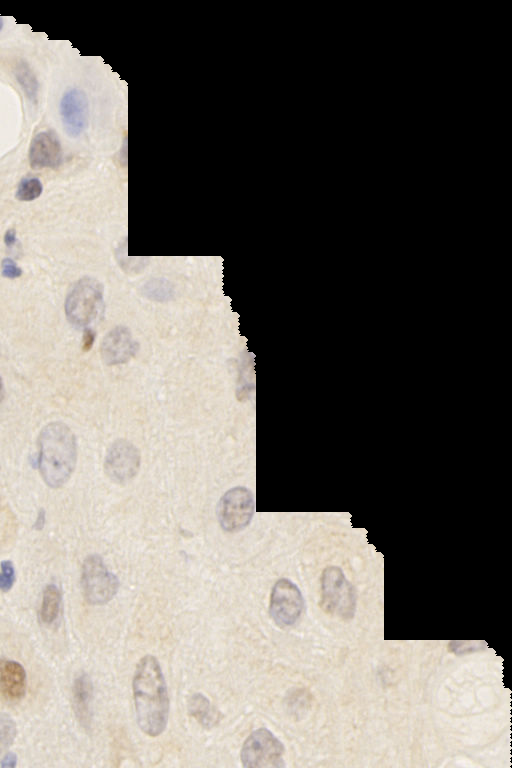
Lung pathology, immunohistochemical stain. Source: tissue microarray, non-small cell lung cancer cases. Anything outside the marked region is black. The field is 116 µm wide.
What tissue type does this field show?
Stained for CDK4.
Tumor.